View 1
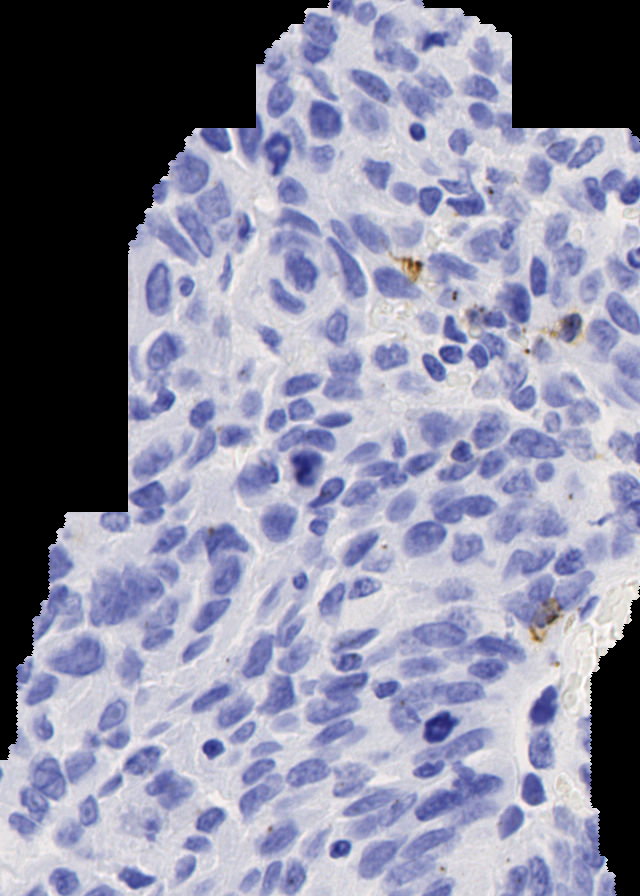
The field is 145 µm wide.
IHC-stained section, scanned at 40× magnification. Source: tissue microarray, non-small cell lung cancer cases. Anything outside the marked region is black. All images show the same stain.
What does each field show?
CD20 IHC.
Tumor tissue.
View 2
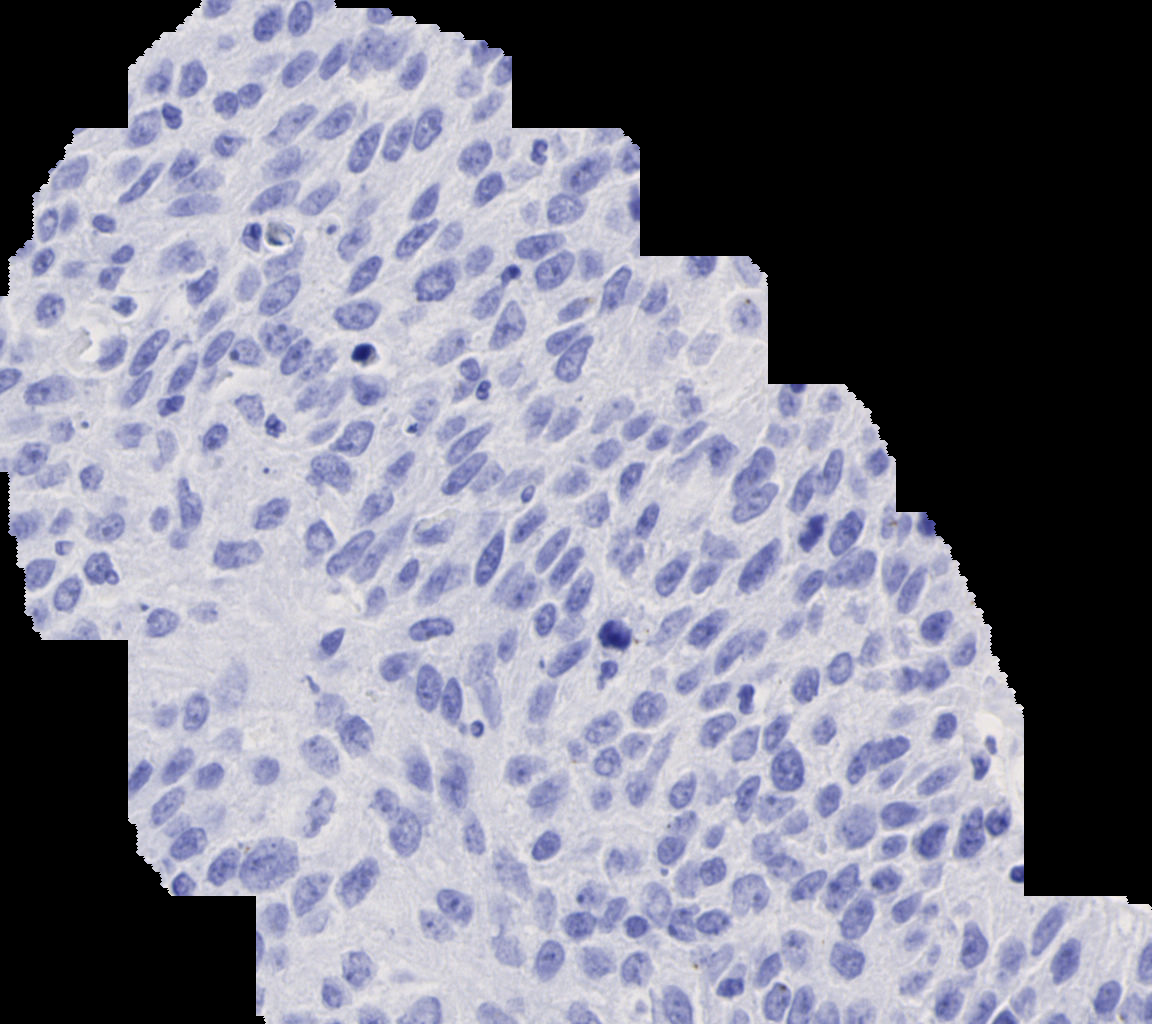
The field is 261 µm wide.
Tumor tissue.
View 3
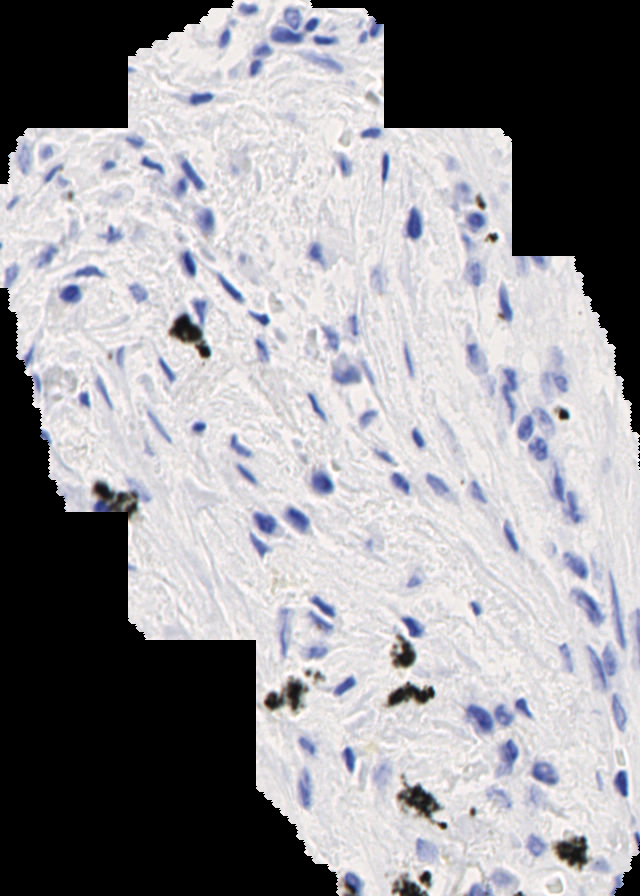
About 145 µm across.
Stroma.